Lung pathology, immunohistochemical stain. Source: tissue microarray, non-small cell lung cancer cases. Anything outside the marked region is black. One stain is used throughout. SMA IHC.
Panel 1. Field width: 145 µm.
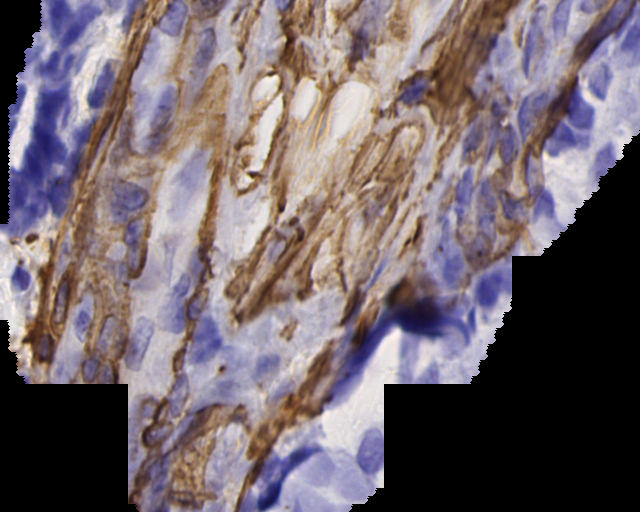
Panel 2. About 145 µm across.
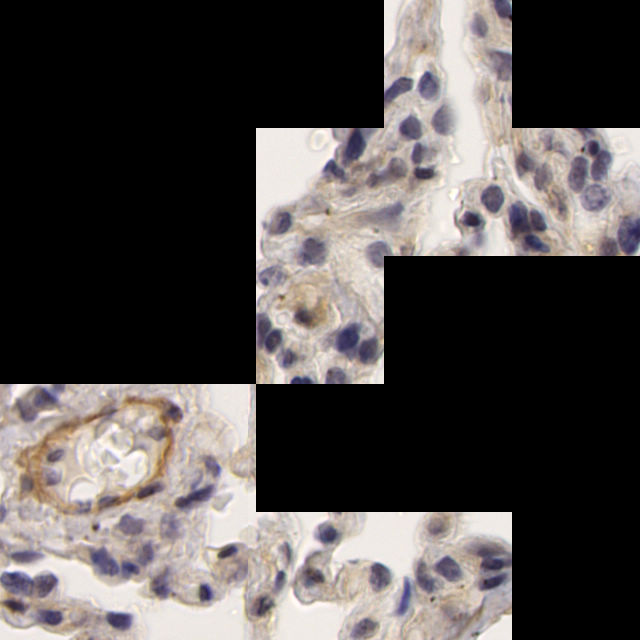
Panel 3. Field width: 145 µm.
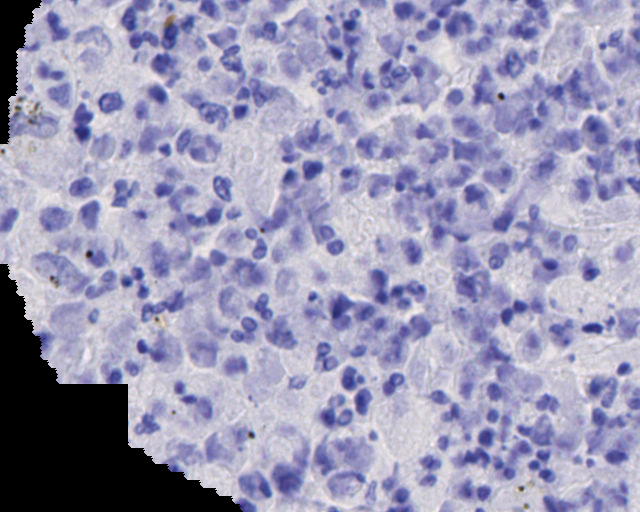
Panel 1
Tissue: stroma
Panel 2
Tissue: alveoli
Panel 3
Tissue: necrosis